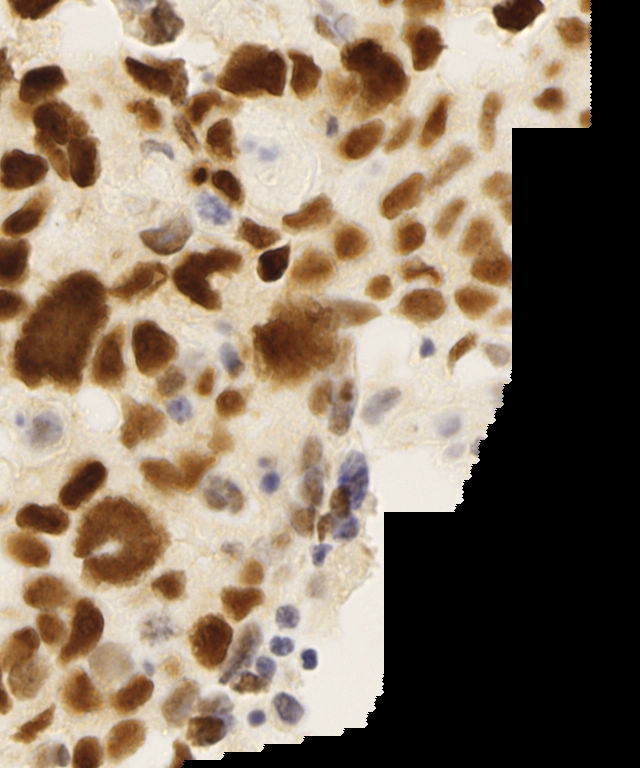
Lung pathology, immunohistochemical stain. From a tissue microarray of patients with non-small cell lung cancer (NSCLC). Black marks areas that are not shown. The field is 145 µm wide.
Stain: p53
Tissue: tumor